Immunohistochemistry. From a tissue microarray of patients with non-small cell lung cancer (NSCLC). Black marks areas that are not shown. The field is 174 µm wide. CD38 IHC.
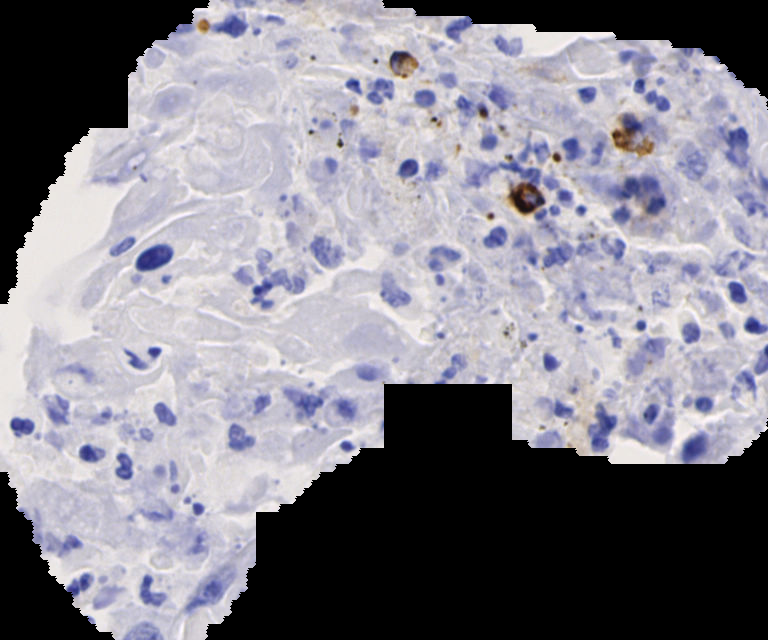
Tissue: necrosis